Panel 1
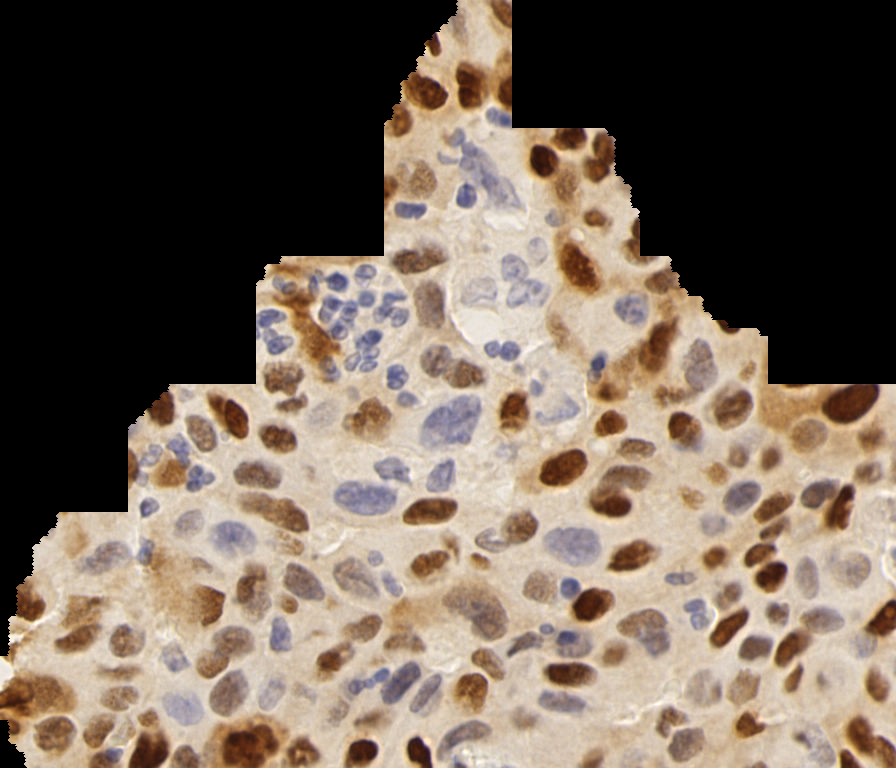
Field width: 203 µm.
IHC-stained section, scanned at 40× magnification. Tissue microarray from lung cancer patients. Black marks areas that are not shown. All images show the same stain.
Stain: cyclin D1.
Tissue type: tumor.
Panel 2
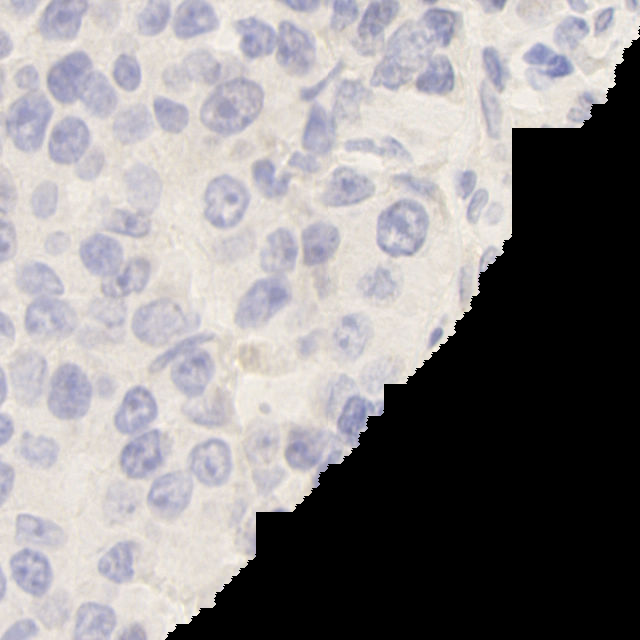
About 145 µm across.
Predominantly tumor.
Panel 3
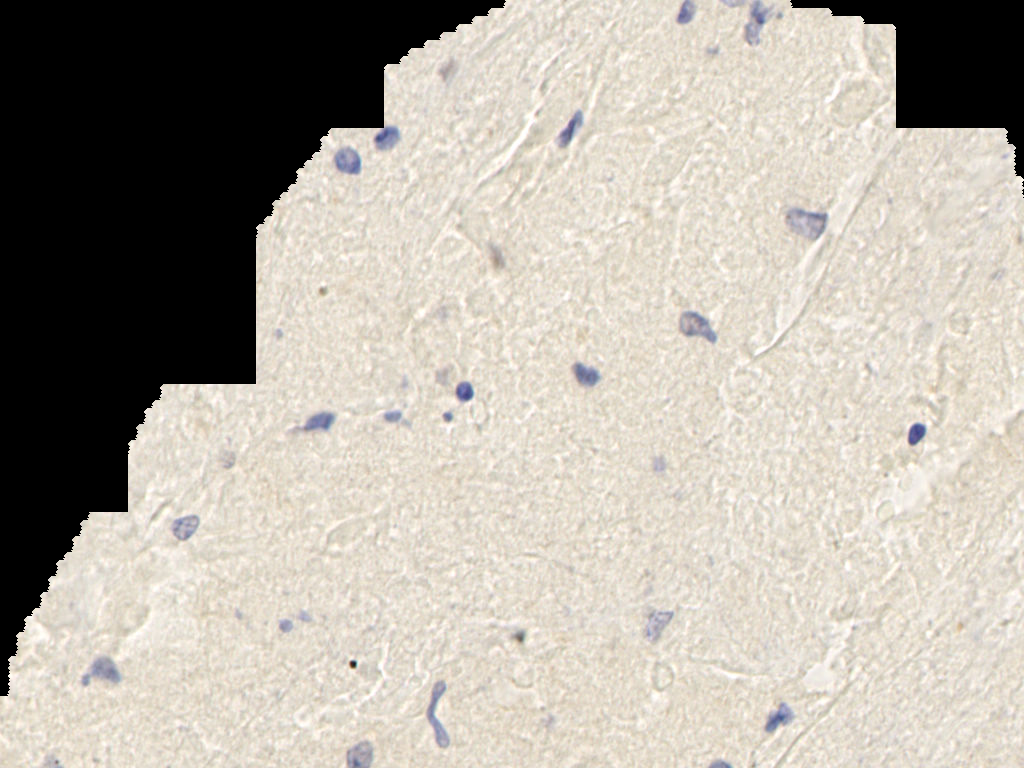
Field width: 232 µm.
This field shows necrotic tissue.